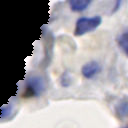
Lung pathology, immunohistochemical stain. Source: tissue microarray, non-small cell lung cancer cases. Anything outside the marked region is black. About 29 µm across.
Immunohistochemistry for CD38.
The field consists mainly of alveoli.